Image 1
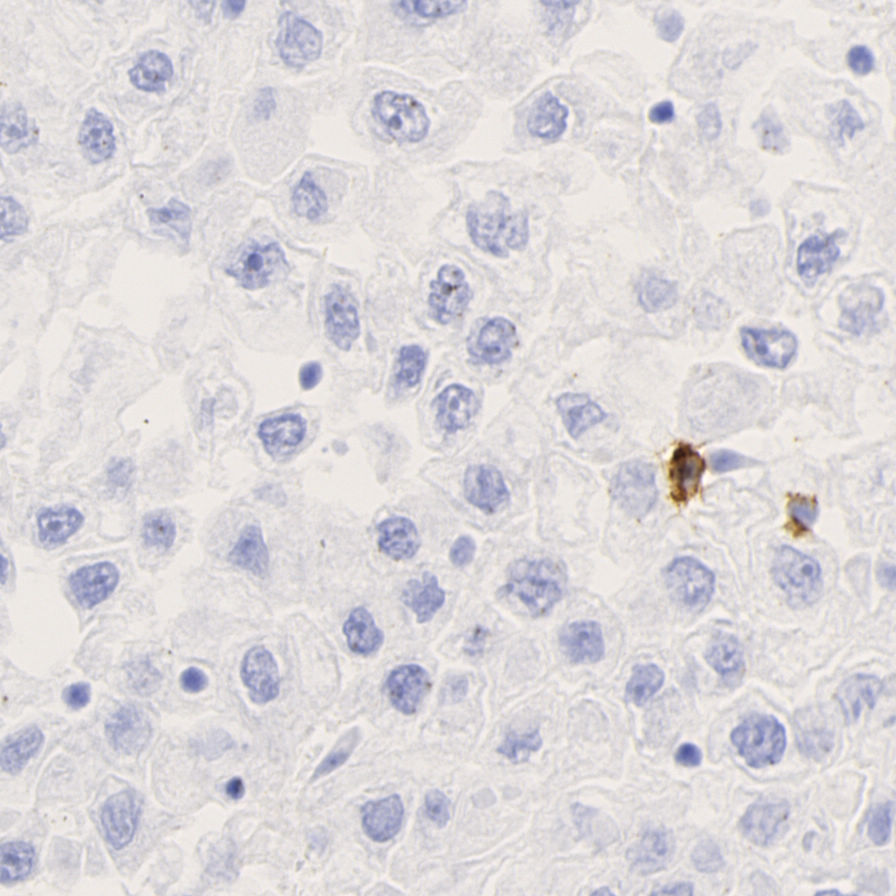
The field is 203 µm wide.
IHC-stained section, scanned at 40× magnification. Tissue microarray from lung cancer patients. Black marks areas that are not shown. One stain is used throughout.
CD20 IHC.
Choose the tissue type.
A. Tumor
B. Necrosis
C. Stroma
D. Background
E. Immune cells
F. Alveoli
A. Tumor
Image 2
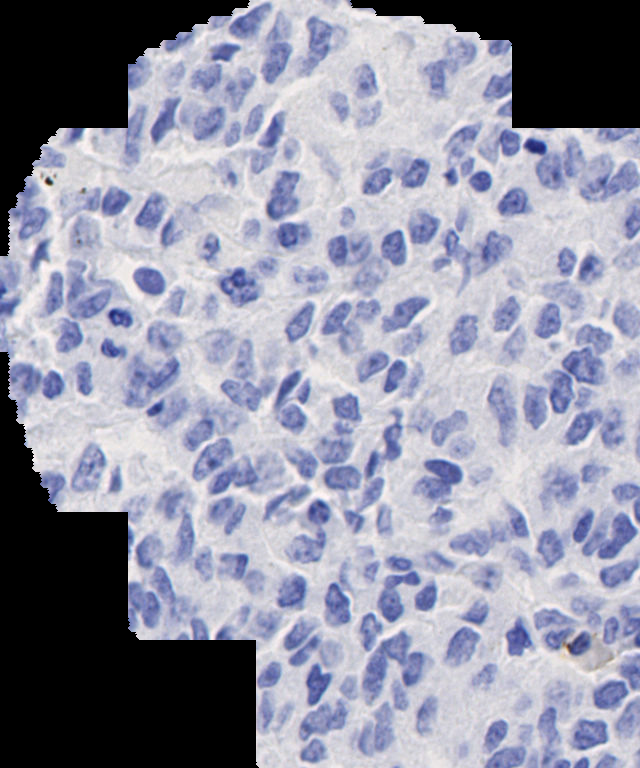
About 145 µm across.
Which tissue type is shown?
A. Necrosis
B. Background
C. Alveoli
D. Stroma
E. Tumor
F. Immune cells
E. Tumor